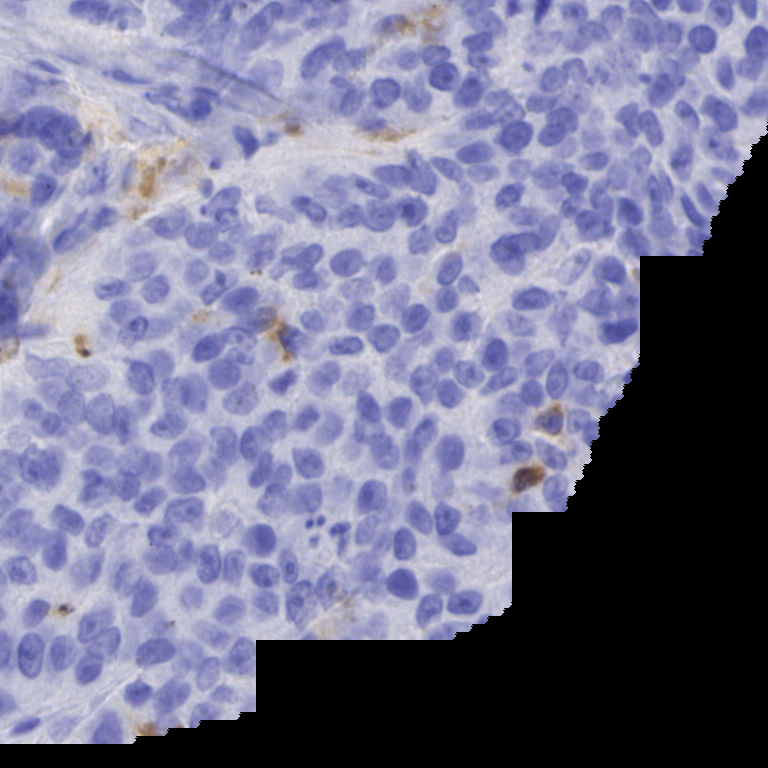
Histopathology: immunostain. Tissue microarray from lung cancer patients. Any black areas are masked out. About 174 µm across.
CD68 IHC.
{"tissue": "tumor"}